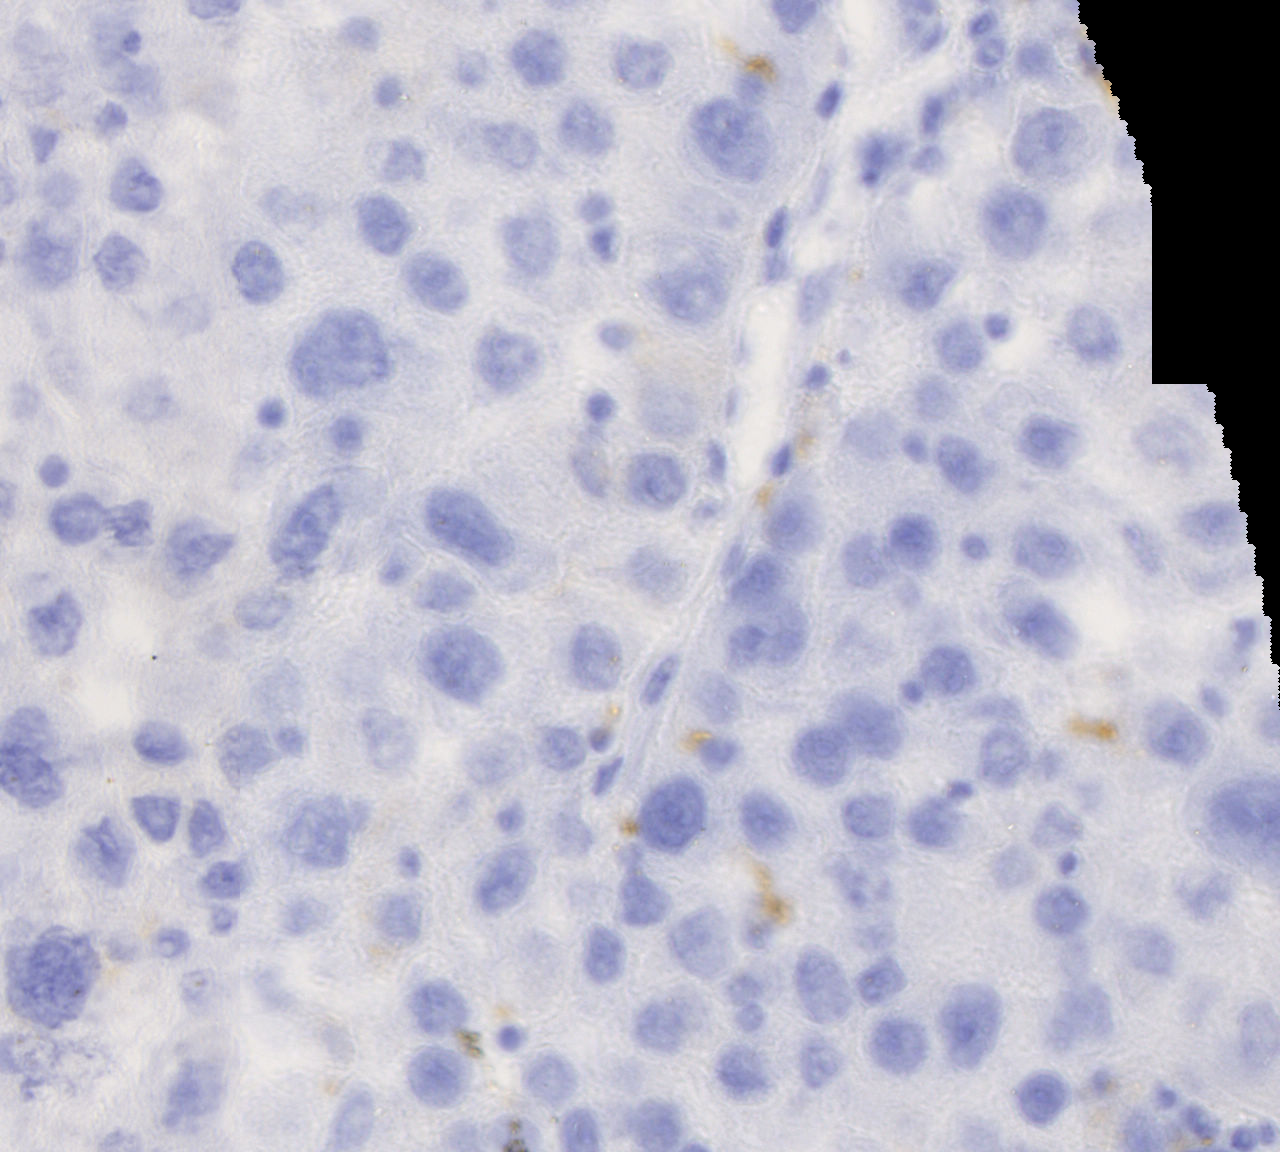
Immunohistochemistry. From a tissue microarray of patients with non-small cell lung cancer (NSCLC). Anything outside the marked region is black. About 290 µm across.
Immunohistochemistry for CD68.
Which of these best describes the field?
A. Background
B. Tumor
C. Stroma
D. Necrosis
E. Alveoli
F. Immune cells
B. Tumor